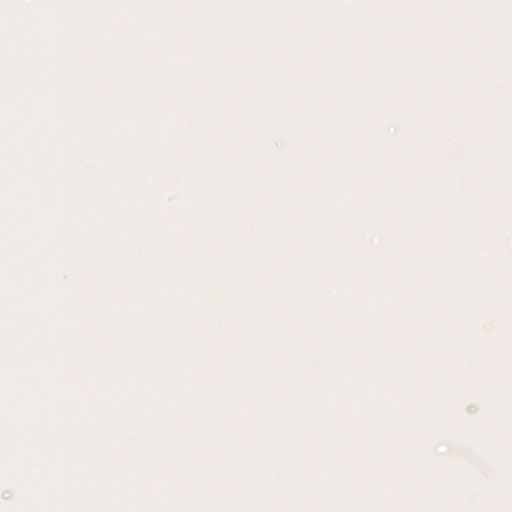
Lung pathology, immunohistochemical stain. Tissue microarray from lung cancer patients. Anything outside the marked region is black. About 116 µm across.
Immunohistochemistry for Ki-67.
Tissue type: background.